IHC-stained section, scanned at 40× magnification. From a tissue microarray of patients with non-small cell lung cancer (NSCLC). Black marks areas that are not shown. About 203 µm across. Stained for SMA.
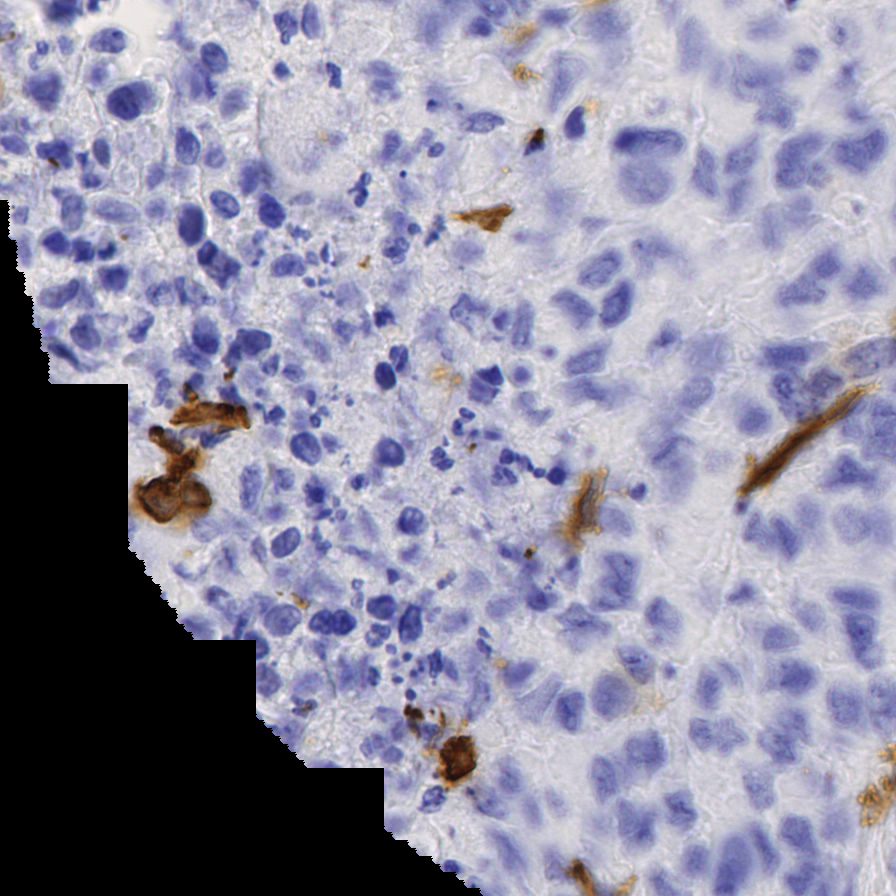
Tissue: tumor